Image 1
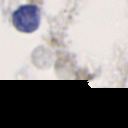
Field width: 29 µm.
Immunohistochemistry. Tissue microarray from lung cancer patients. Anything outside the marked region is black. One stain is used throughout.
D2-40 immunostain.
This field shows alveolar tissue.
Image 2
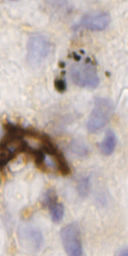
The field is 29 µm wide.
This field shows alveolar tissue.